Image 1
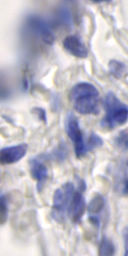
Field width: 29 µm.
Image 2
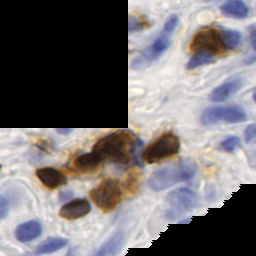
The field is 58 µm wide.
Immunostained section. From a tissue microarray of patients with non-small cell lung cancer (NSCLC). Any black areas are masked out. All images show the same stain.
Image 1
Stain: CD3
Tissue: alveoli
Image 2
Tissue: alveoli